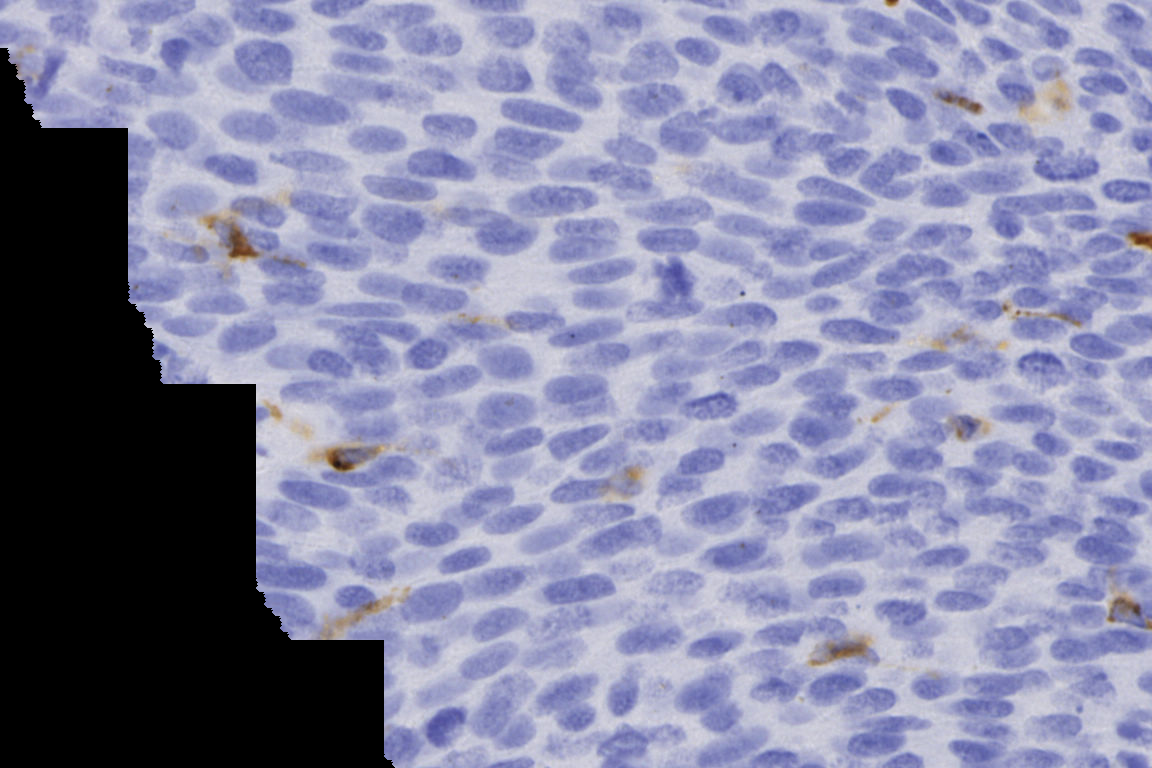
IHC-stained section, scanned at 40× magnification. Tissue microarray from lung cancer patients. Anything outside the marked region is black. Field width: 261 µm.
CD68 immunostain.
This field shows tumor tissue.